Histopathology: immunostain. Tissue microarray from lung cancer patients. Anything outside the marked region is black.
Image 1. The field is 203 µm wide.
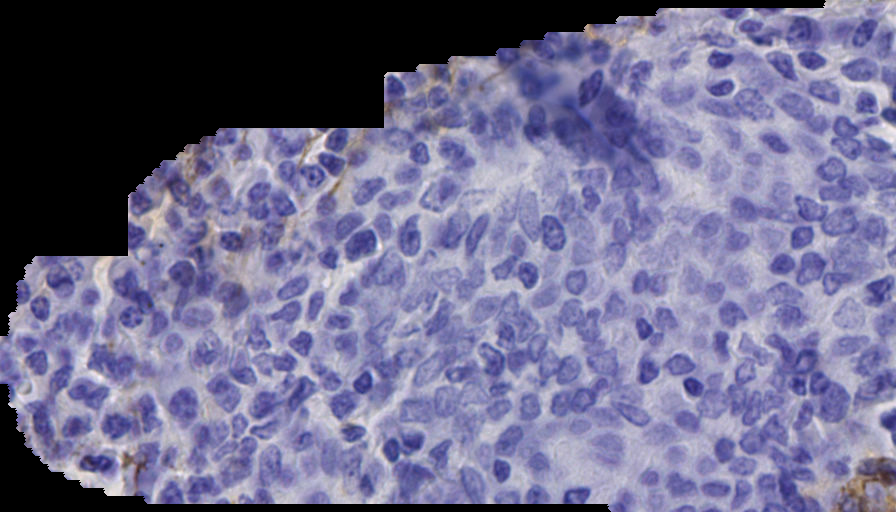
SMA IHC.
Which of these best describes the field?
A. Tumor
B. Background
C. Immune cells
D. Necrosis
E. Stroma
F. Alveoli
A. Tumor
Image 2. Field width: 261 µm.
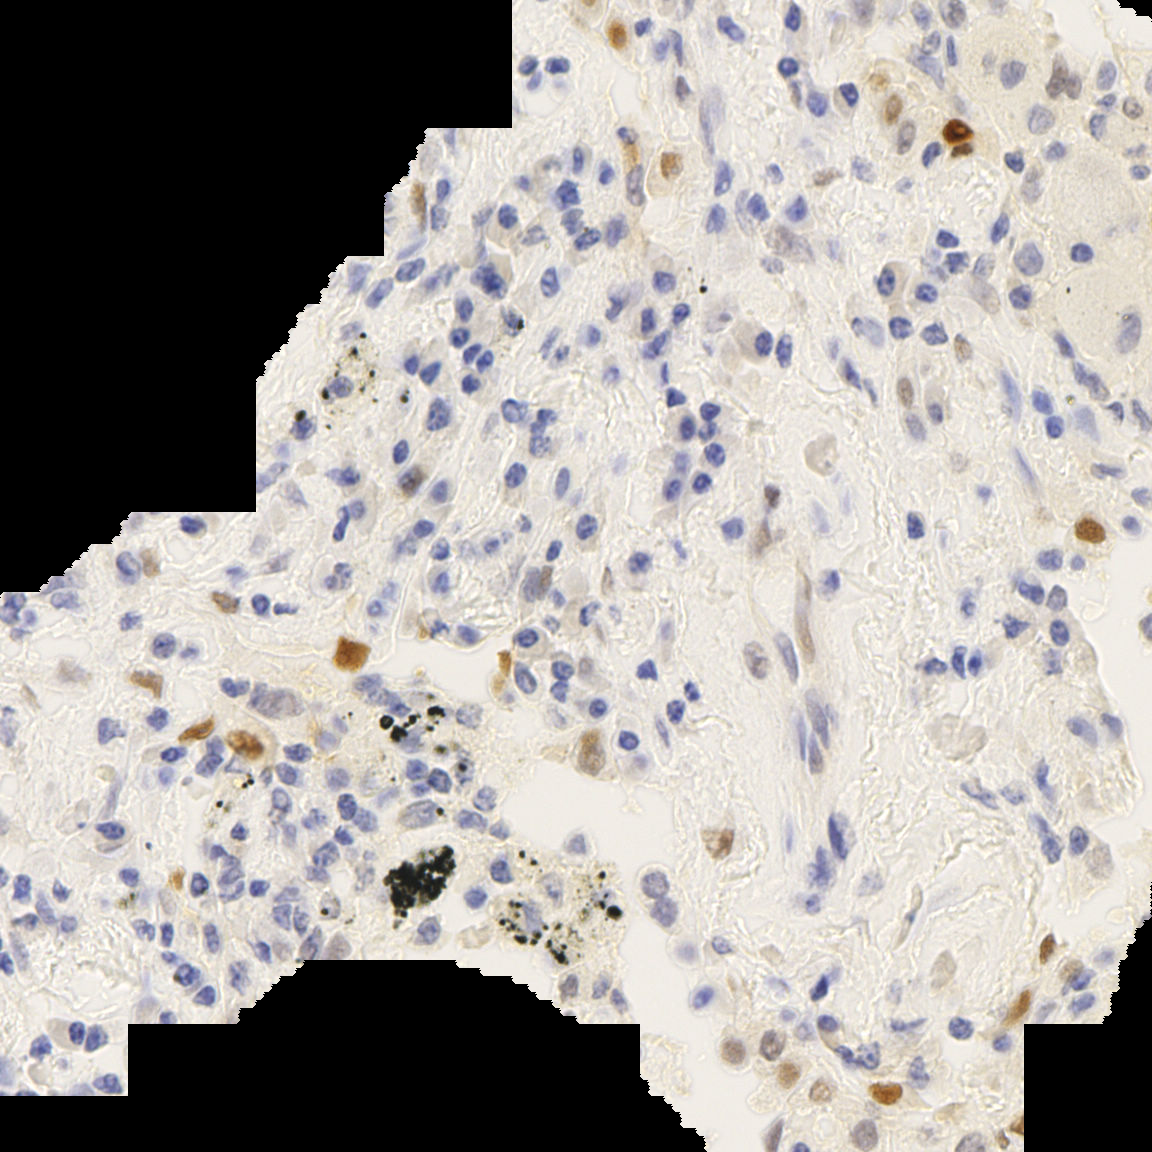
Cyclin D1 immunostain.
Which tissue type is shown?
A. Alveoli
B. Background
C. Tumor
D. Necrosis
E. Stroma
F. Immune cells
E. Stroma